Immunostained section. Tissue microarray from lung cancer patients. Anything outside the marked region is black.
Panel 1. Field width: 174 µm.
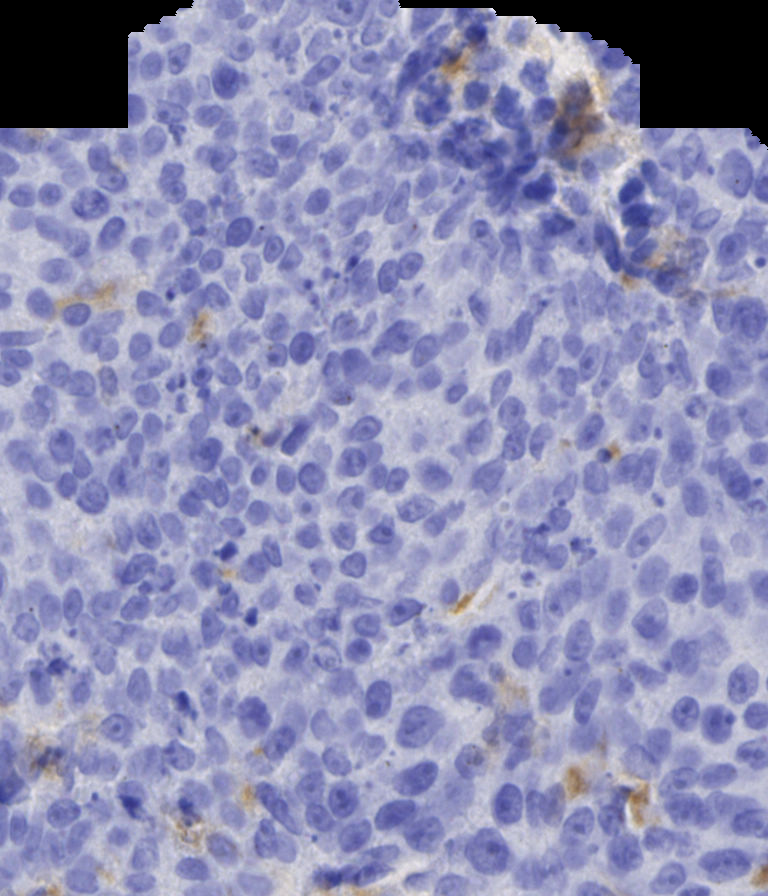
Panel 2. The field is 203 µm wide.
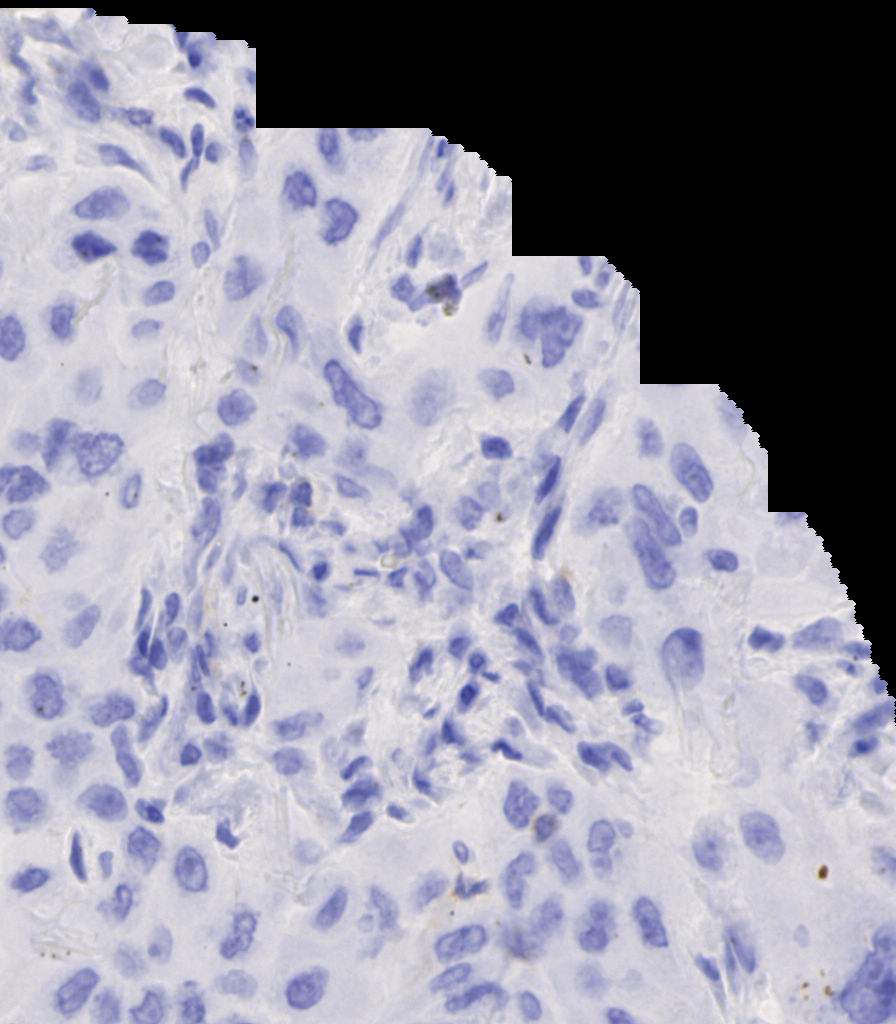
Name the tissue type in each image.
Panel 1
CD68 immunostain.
Tumor.
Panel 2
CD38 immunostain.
Tumor.